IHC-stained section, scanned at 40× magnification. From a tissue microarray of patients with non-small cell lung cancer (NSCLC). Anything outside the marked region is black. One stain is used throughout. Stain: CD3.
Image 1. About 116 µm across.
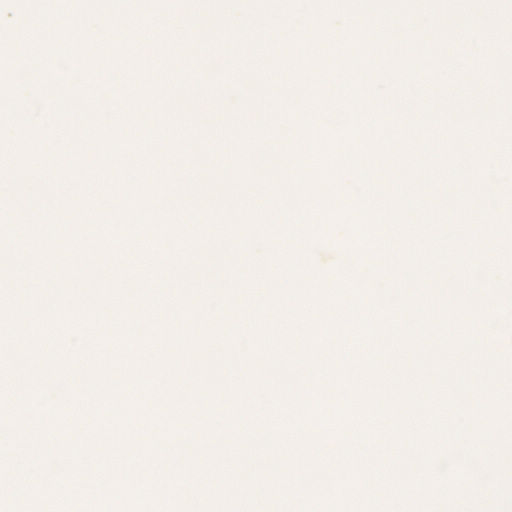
Tissue type: background.
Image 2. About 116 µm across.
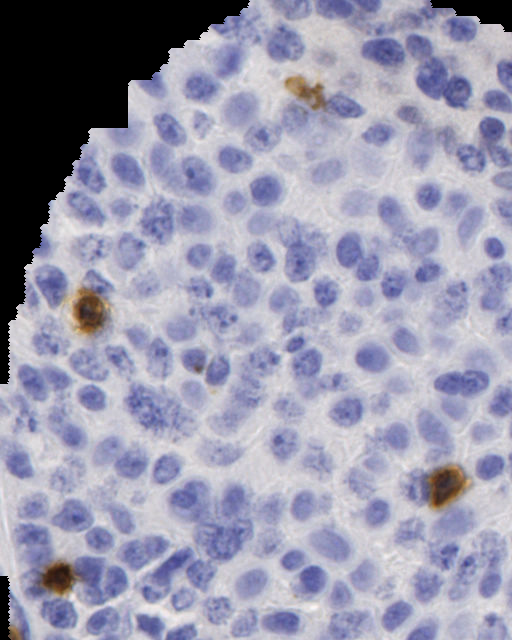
The region was marked as tumor.